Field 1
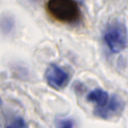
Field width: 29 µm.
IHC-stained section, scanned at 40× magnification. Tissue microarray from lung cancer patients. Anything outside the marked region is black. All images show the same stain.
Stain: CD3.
This field shows alveoli.
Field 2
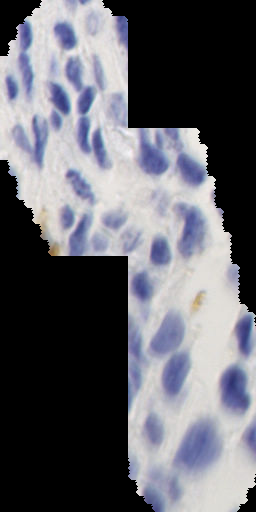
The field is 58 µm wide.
Tumor.
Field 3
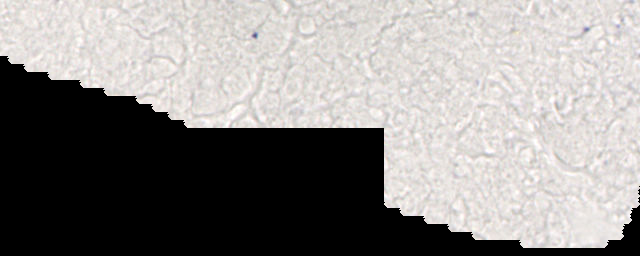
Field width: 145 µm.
Predominantly necrosis.
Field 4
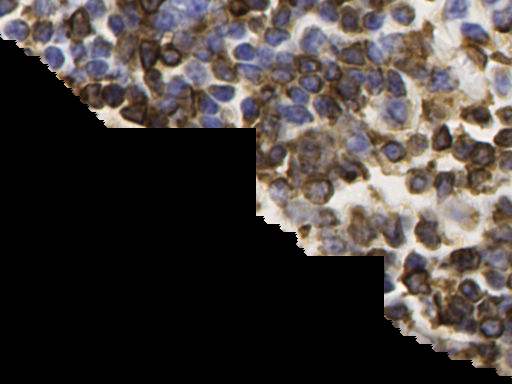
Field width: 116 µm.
Predominantly immune cells.
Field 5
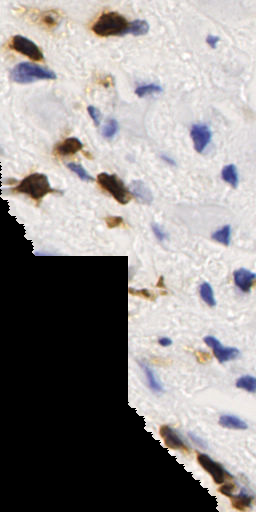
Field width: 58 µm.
Stromal tissue.